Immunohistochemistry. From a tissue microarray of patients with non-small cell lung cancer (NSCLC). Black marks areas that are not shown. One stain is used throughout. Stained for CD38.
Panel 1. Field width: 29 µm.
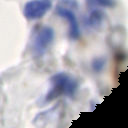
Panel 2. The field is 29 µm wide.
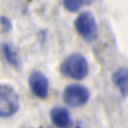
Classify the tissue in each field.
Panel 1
Alveoli.
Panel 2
Alveoli.